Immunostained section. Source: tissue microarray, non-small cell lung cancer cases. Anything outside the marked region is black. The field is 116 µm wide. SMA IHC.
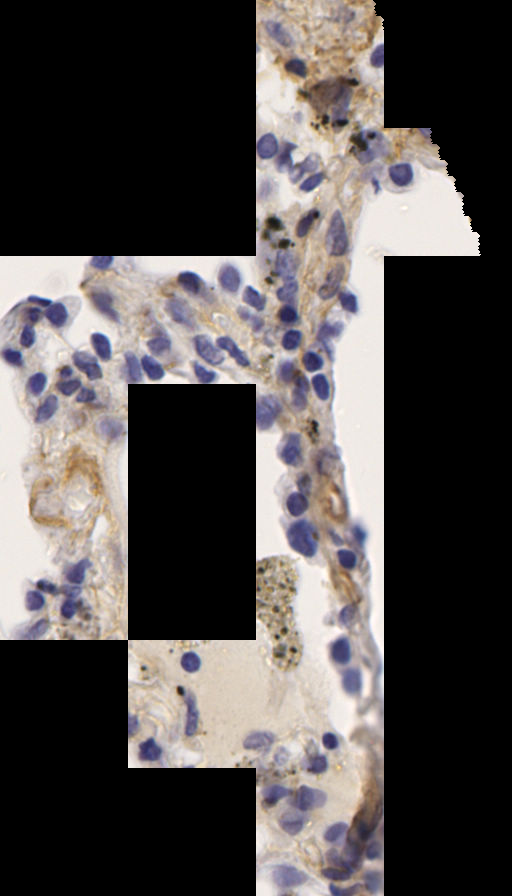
The region was marked as alveolar tissue.